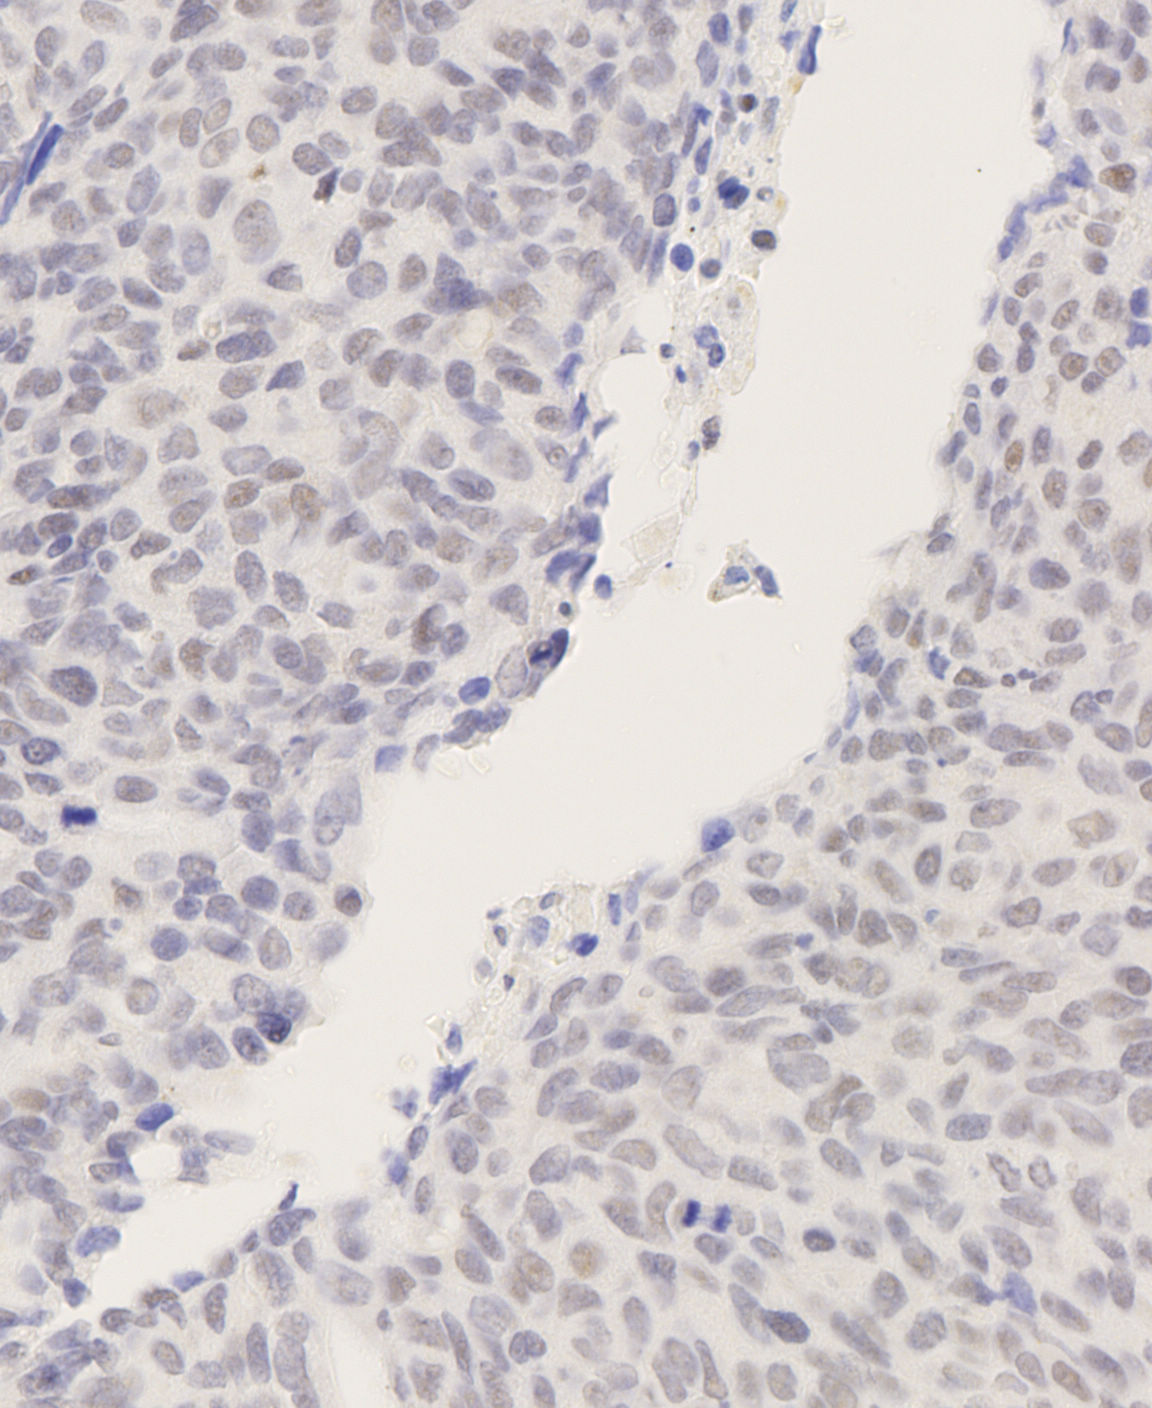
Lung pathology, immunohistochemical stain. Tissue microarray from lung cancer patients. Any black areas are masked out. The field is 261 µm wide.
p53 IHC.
Tumor tissue.